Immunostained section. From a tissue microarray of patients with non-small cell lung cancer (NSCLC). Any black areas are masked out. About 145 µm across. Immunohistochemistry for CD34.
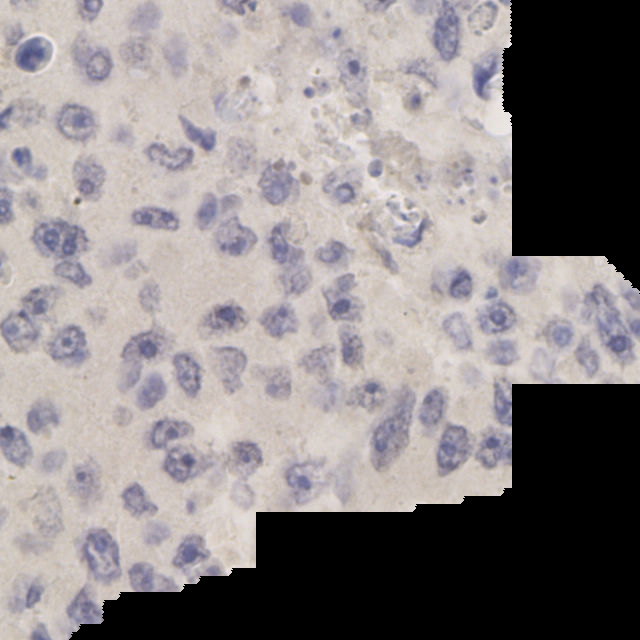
Predominantly tumor tissue.